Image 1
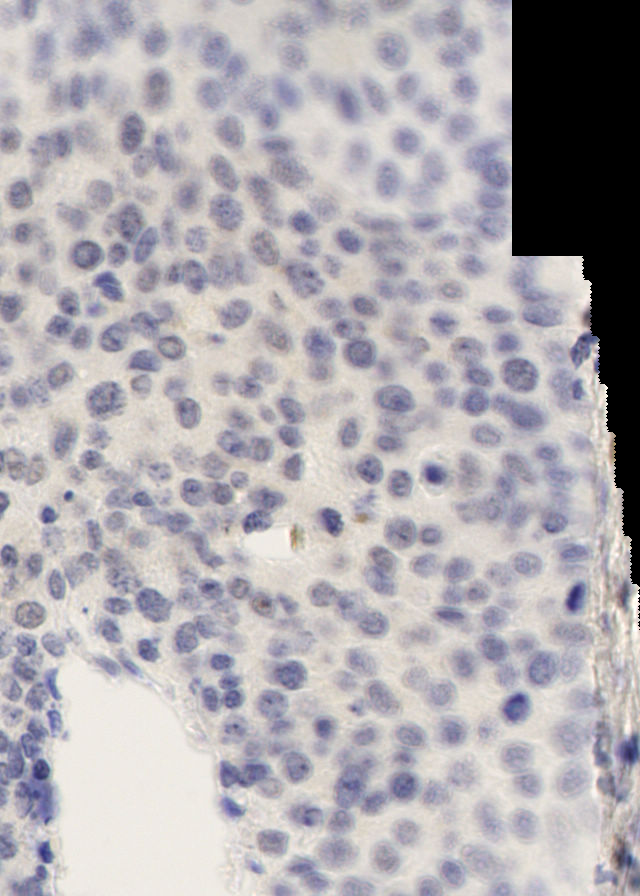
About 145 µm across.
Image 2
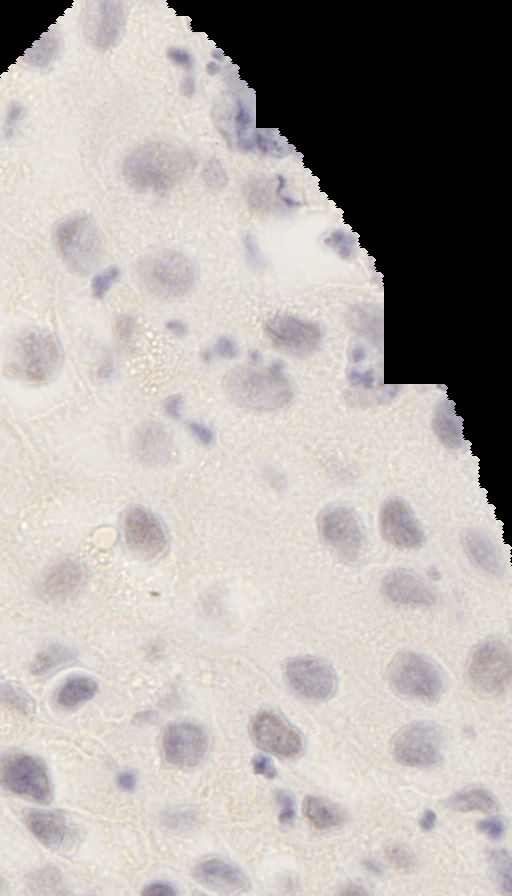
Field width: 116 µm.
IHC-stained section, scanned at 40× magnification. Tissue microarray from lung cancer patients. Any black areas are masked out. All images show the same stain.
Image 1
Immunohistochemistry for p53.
Tumor cells.
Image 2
The field consists mainly of tumor cells.